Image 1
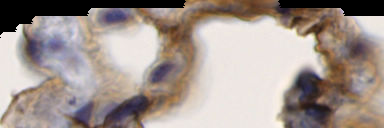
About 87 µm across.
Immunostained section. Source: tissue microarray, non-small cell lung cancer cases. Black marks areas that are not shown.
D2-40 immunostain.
Predominantly alveoli.
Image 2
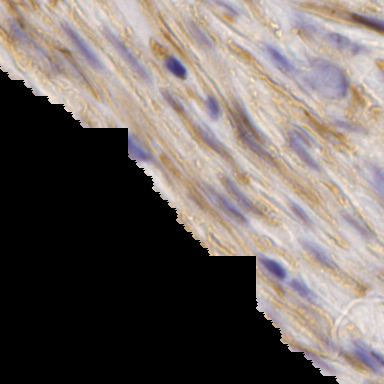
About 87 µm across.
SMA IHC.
The region was marked as stroma.